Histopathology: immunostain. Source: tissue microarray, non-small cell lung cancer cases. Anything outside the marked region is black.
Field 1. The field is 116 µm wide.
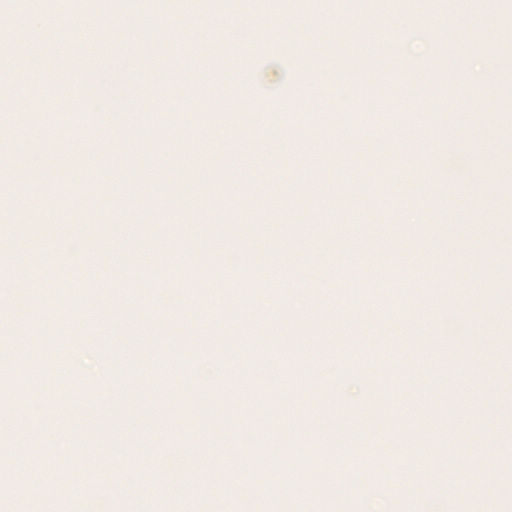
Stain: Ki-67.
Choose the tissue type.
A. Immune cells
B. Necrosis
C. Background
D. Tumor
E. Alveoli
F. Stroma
C. Background
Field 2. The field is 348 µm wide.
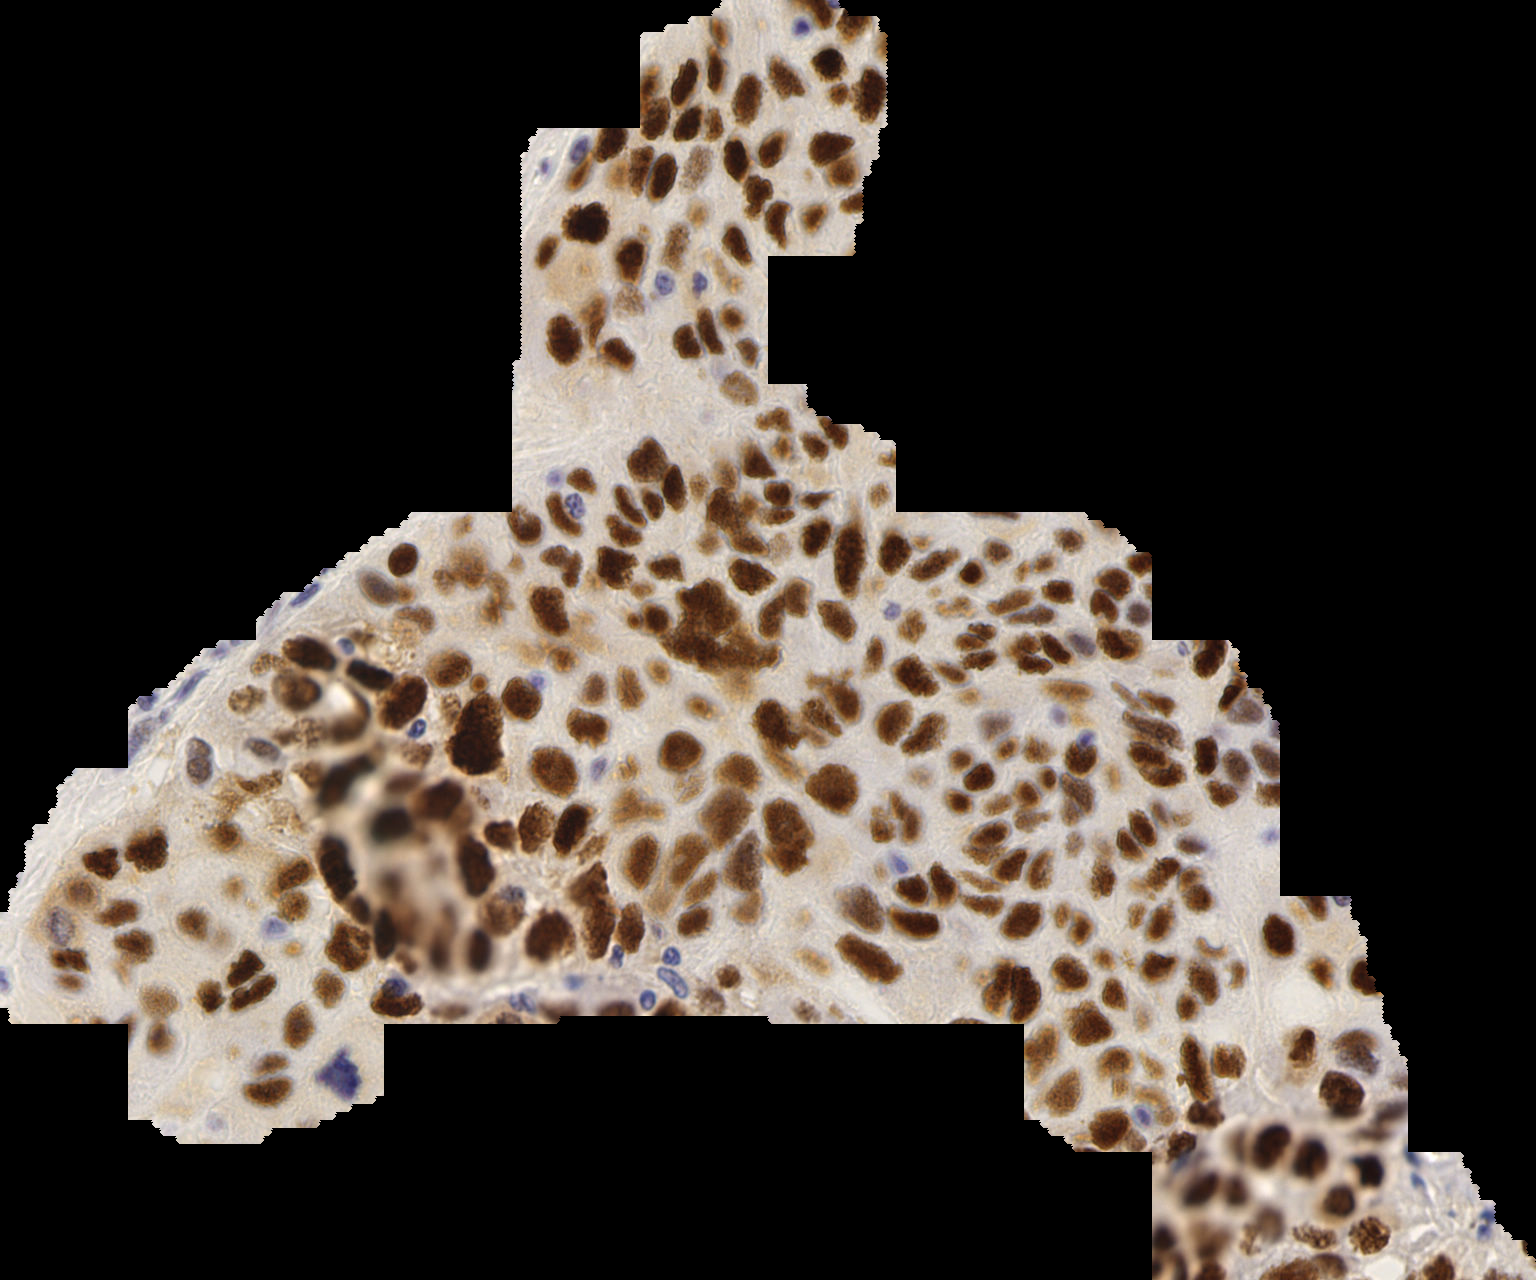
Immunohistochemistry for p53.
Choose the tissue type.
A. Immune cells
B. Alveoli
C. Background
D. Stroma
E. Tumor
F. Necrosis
E. Tumor